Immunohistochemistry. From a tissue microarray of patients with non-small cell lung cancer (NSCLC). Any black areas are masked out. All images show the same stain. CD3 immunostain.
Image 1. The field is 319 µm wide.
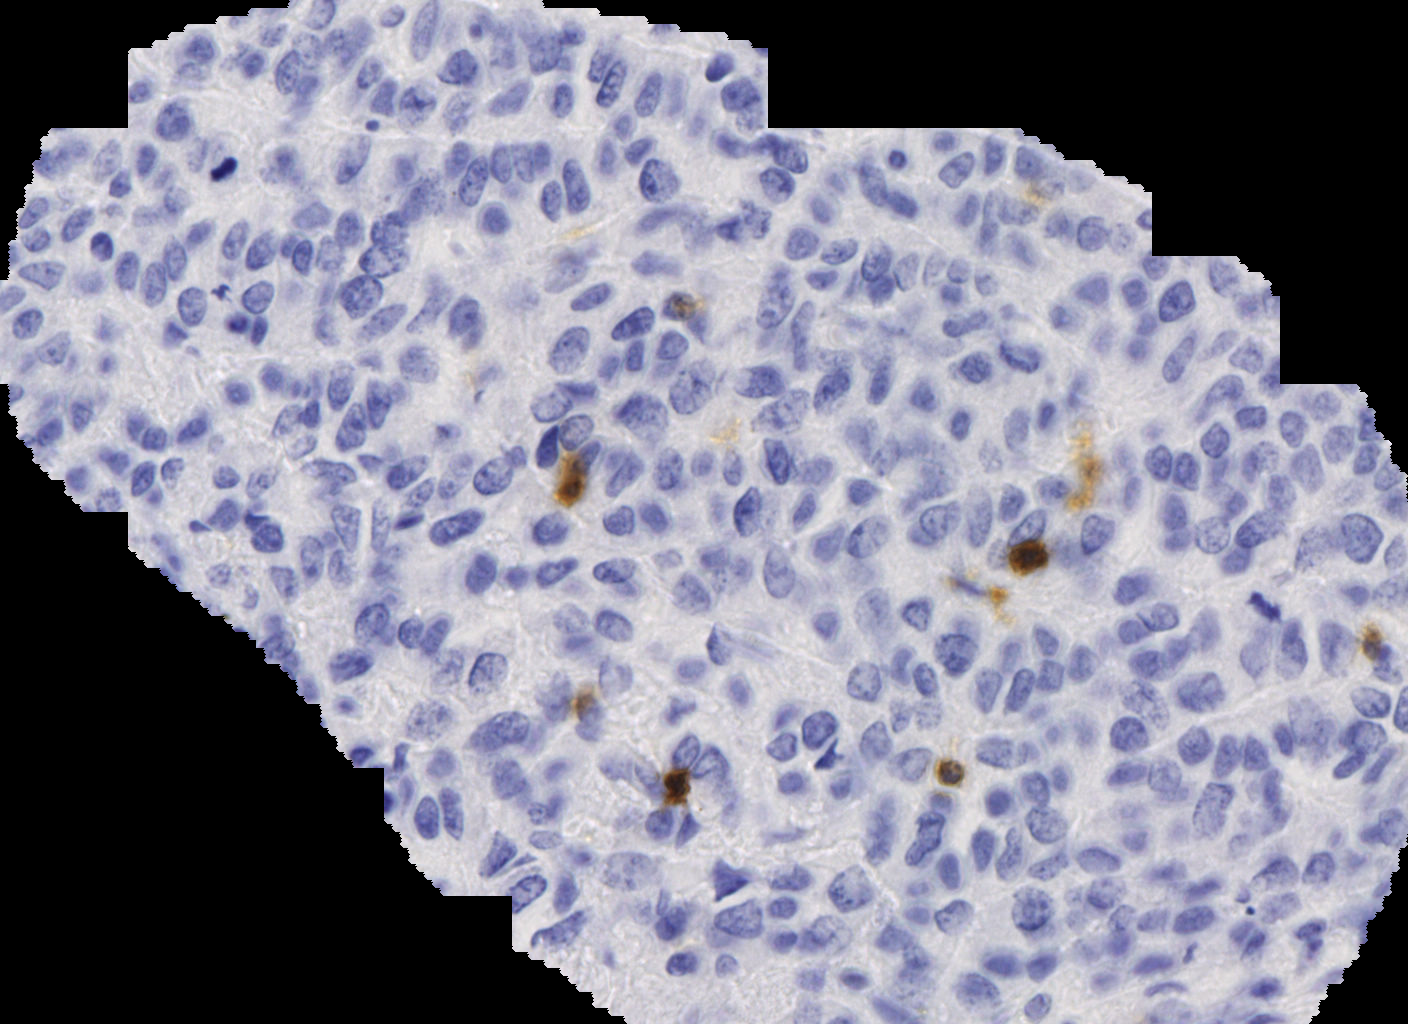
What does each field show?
Tumor cells.
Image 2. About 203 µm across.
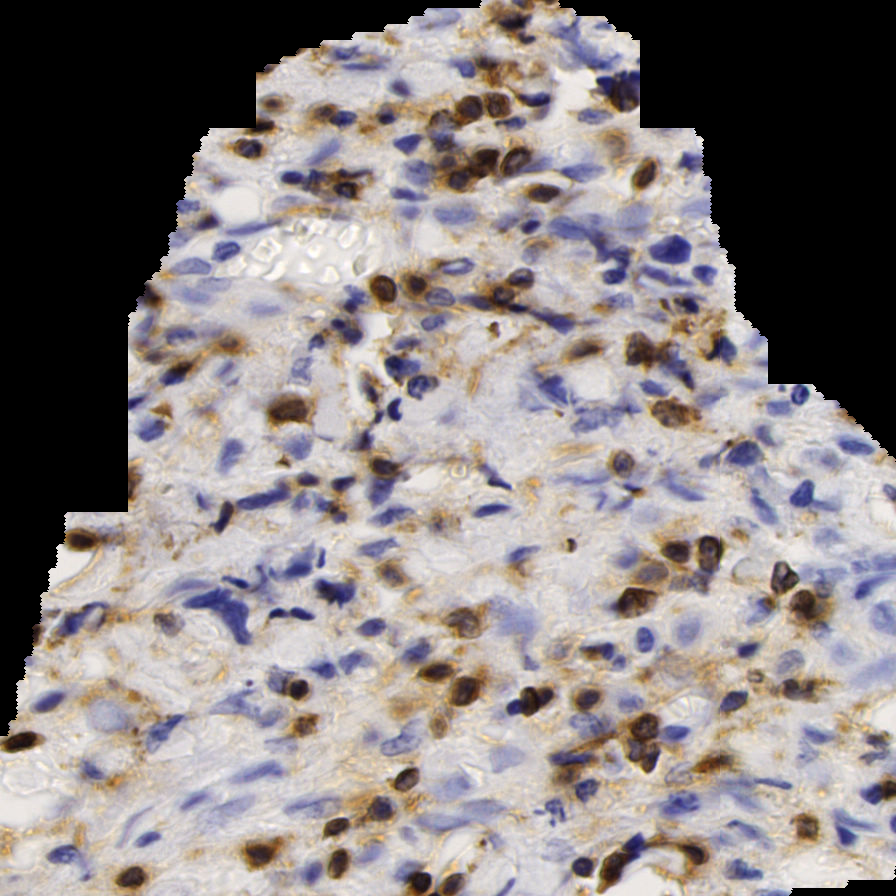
Immune cells.
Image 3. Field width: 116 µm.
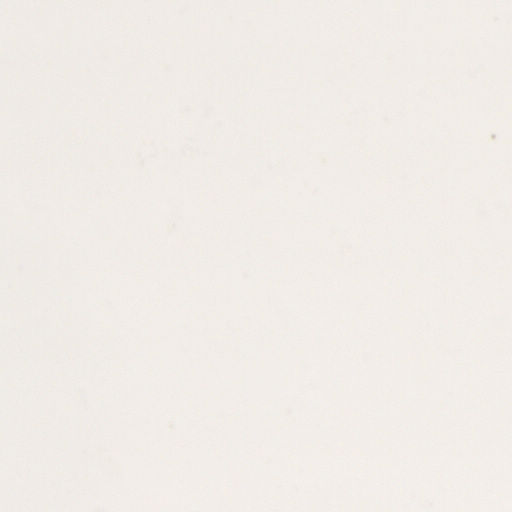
Background.